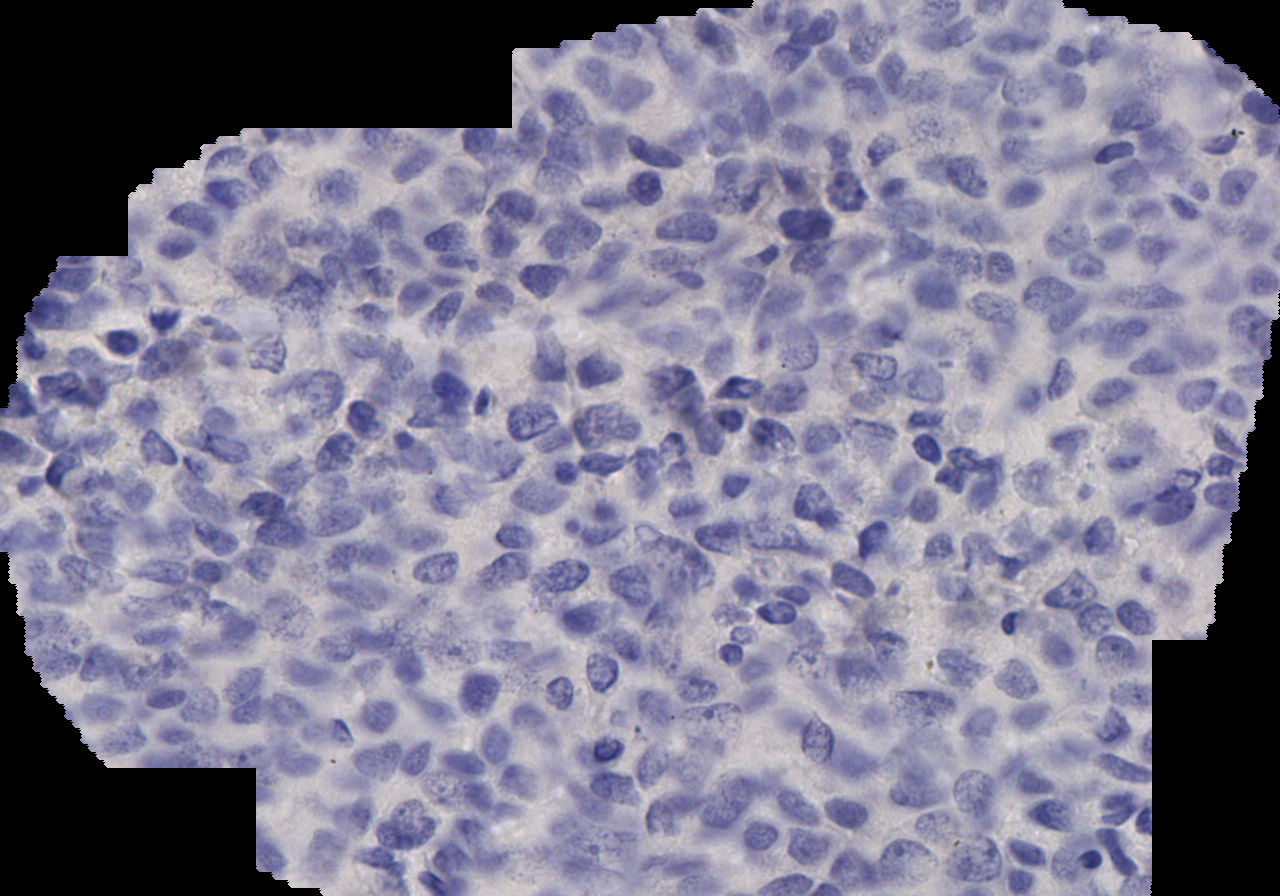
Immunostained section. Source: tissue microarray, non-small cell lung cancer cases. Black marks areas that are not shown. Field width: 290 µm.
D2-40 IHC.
The field consists mainly of tumor cells.